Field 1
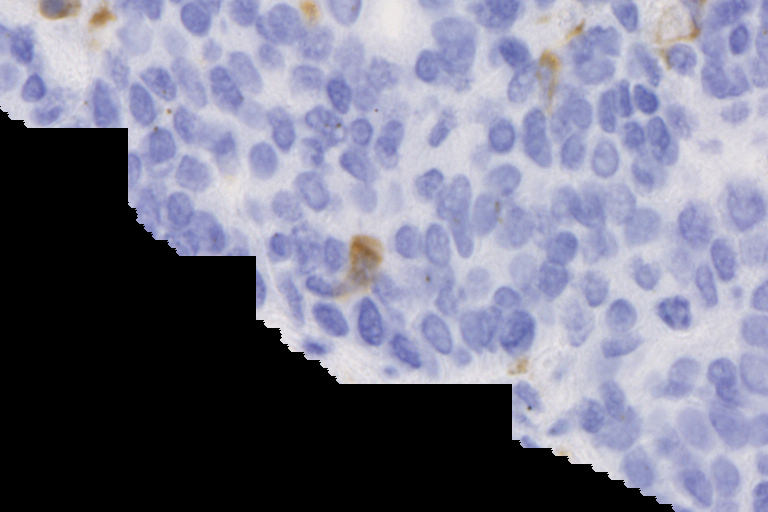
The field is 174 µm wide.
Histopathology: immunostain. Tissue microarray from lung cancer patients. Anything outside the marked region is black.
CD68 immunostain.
Tissue type: tumor.
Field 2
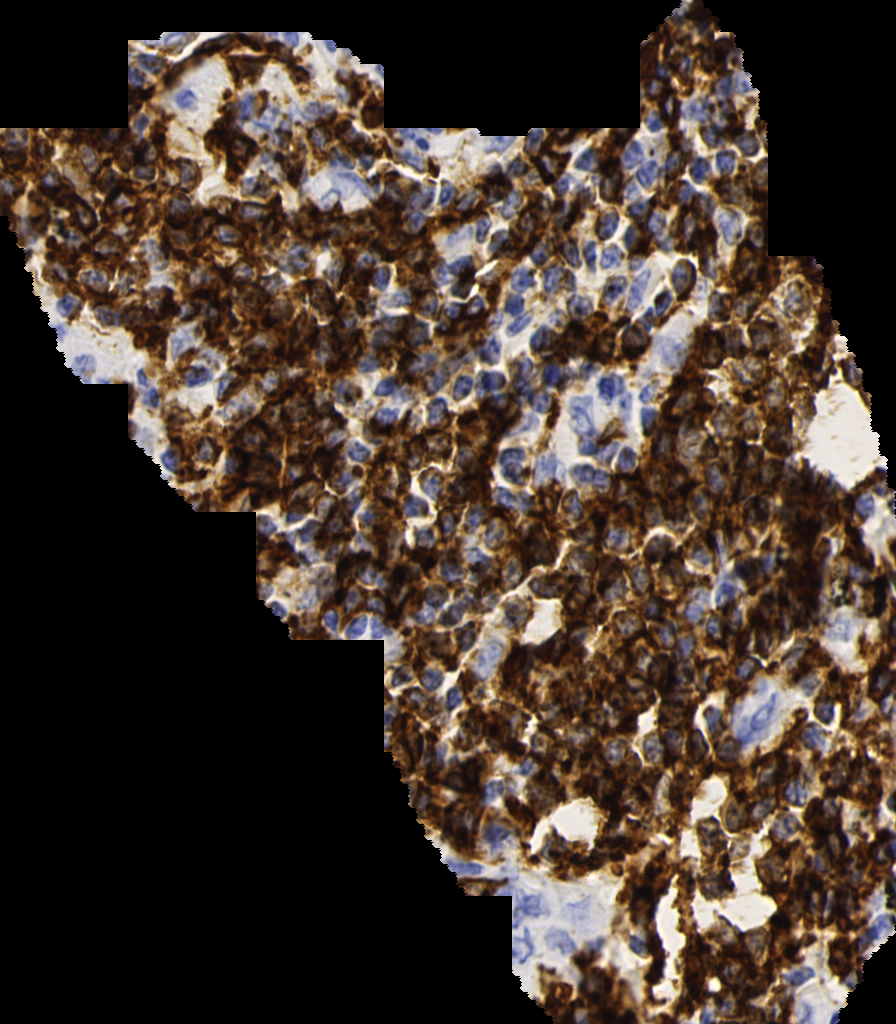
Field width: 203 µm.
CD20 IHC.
The field consists mainly of immune cells.
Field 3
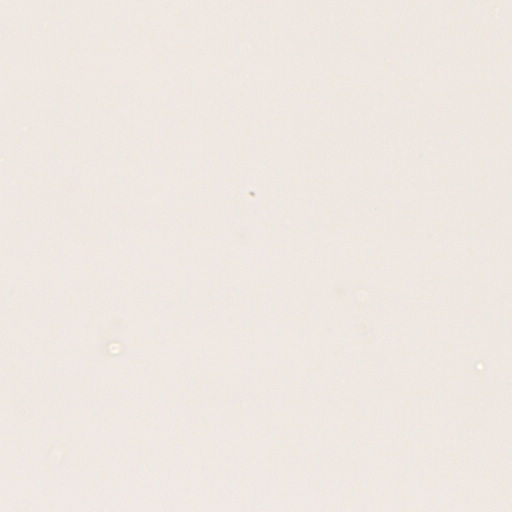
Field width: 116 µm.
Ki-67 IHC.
Background.